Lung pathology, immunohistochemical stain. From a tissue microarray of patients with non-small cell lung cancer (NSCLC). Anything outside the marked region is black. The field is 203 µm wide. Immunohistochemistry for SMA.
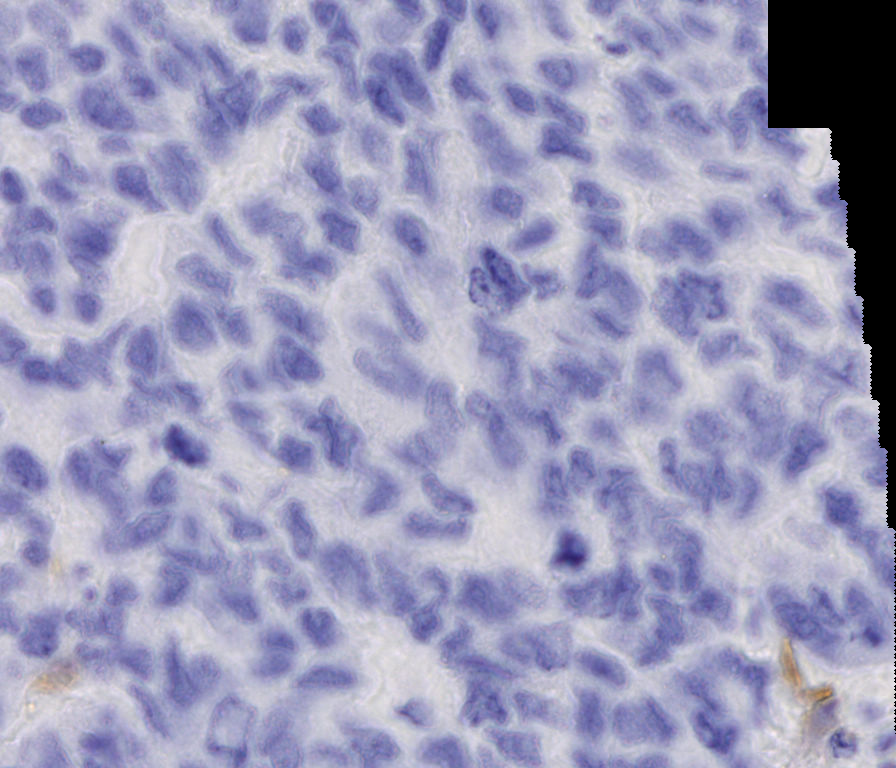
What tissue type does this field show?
Tumor.